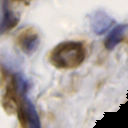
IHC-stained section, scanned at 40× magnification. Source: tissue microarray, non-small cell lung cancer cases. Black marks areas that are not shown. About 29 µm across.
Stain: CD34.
The region was marked as alveoli.